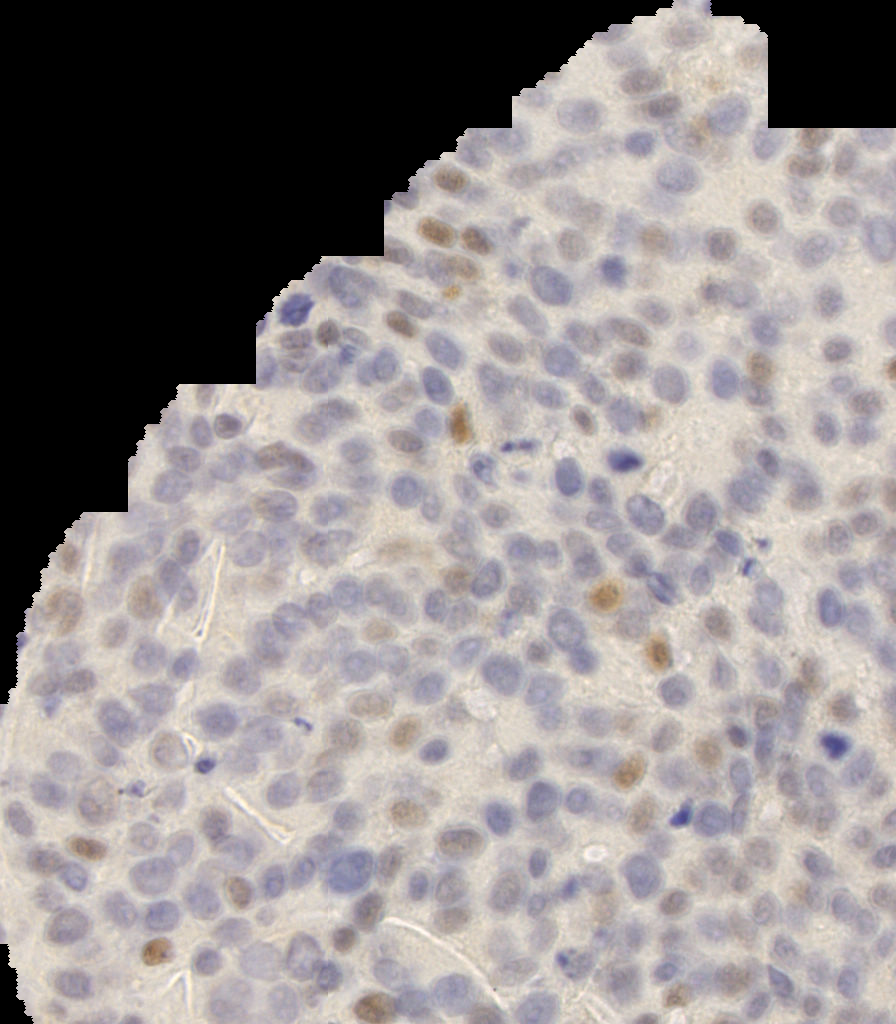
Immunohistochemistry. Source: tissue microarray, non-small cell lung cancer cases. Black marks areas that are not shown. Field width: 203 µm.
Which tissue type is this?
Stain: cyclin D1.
Tumor cells.